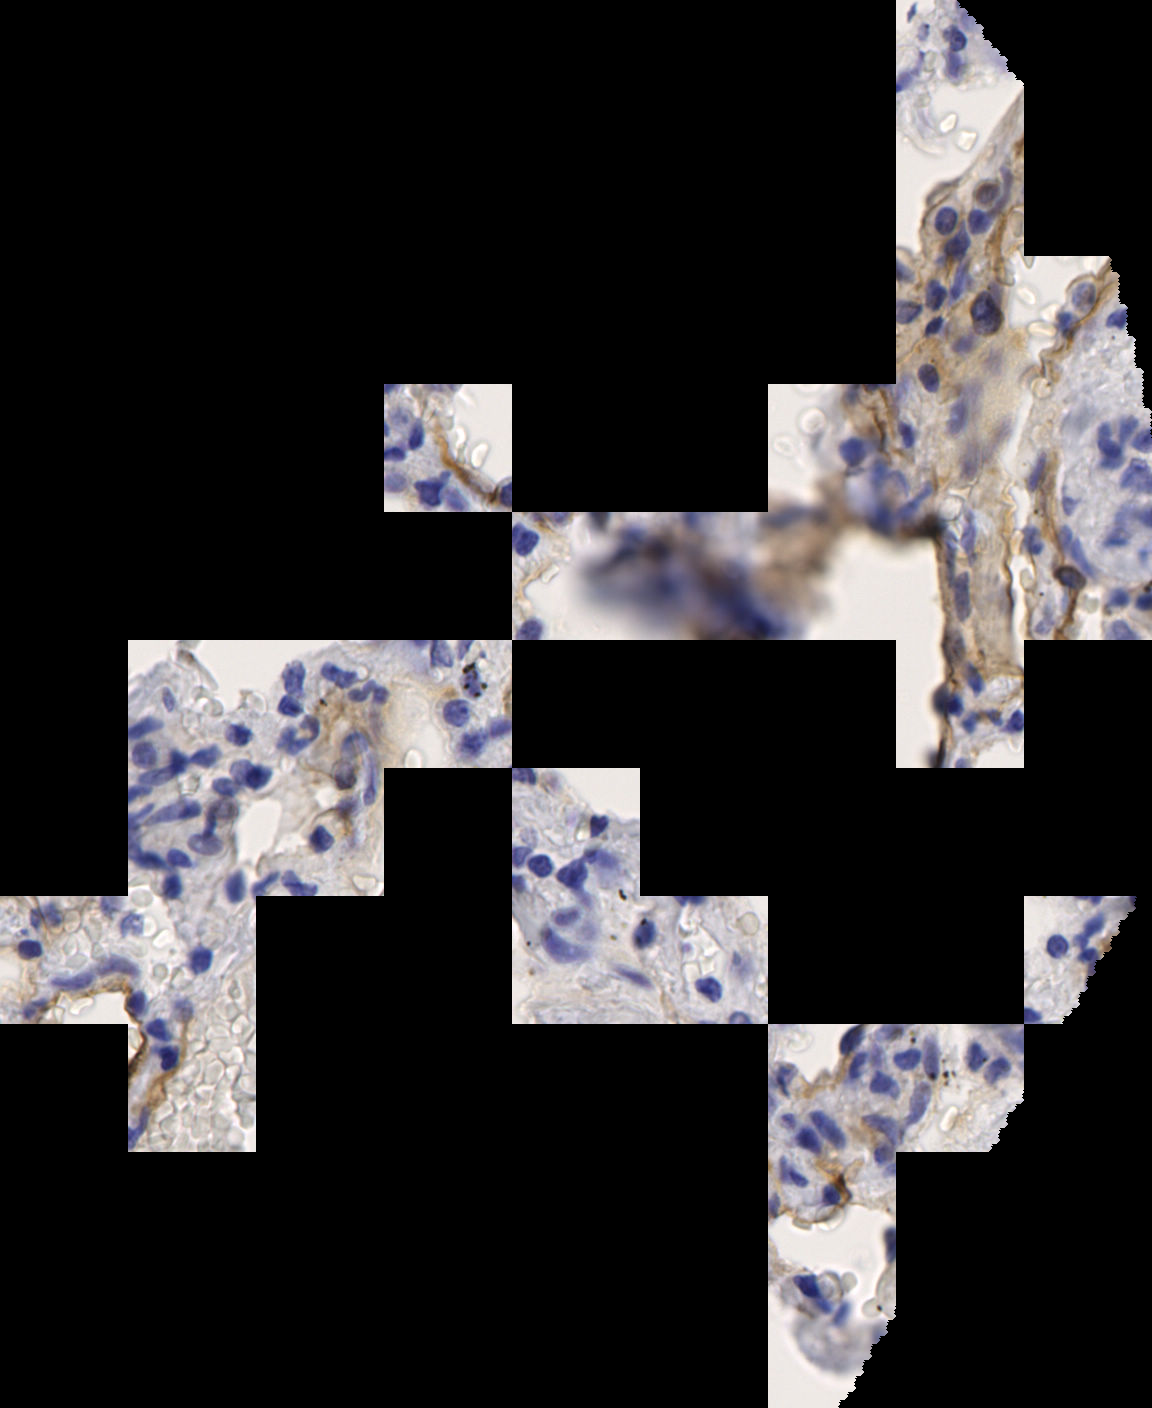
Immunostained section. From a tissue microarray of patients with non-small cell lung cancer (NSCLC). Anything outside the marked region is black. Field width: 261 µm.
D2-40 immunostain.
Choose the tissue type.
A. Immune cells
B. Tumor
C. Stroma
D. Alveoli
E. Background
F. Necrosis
D. Alveoli